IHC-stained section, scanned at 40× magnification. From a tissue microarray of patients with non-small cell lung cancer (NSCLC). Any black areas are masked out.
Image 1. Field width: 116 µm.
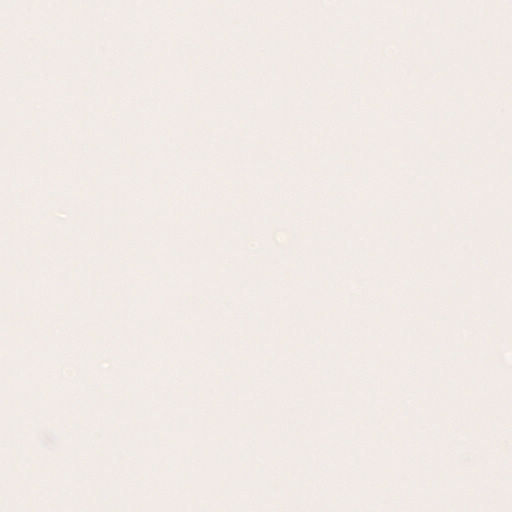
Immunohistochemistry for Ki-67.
Tissue type: background.
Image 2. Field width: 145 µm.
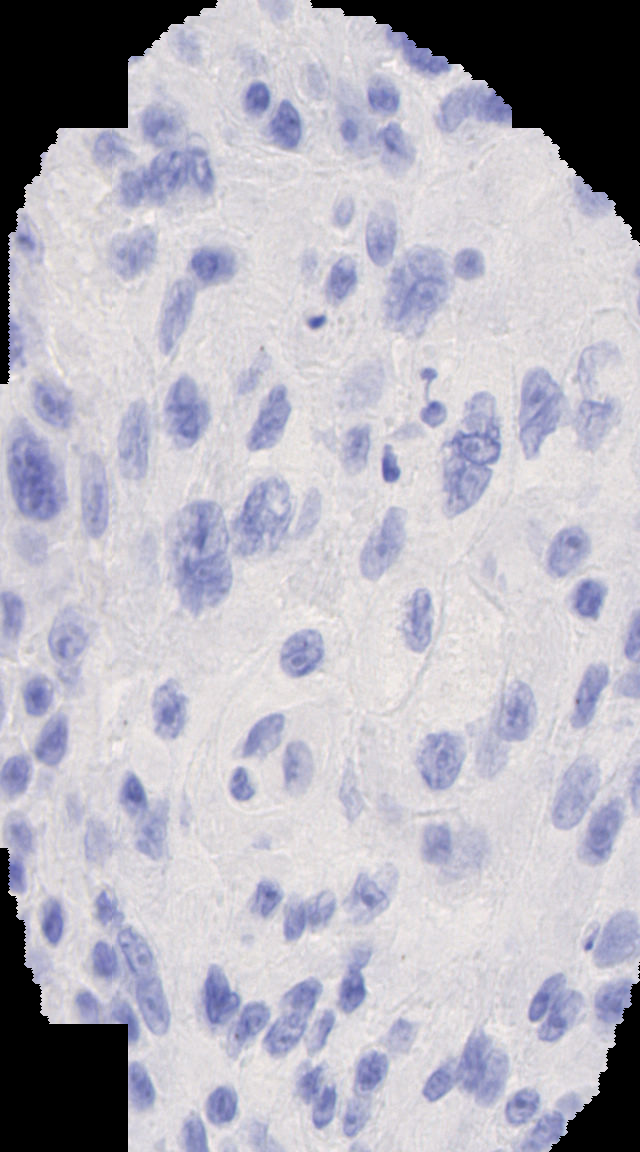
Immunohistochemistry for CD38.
The field consists mainly of tumor.
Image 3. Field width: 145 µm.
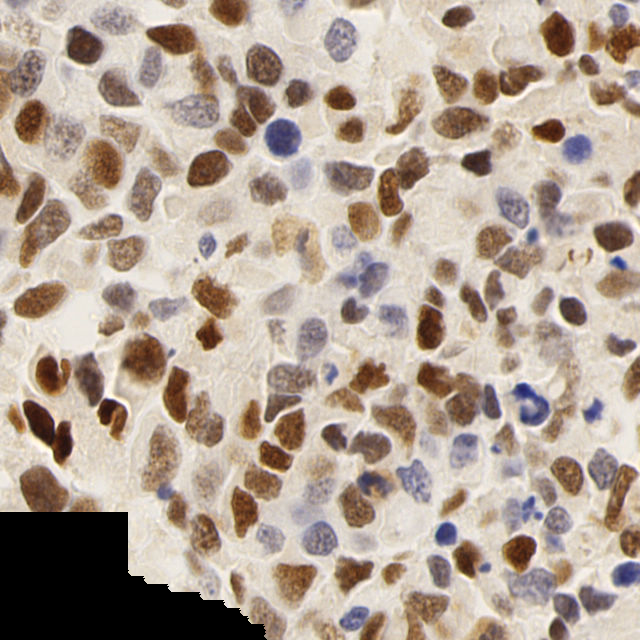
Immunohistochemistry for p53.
The field consists mainly of tumor.